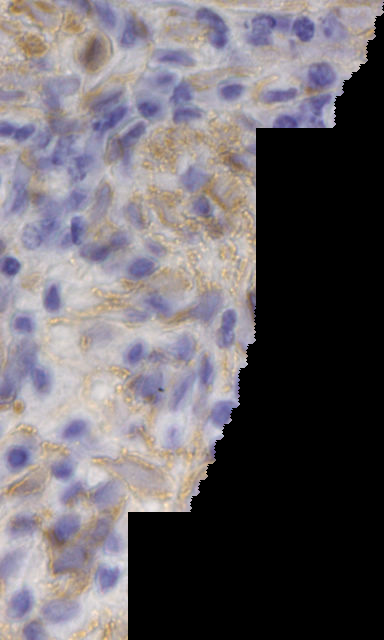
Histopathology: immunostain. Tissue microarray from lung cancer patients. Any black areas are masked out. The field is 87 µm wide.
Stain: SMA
Tissue: stroma